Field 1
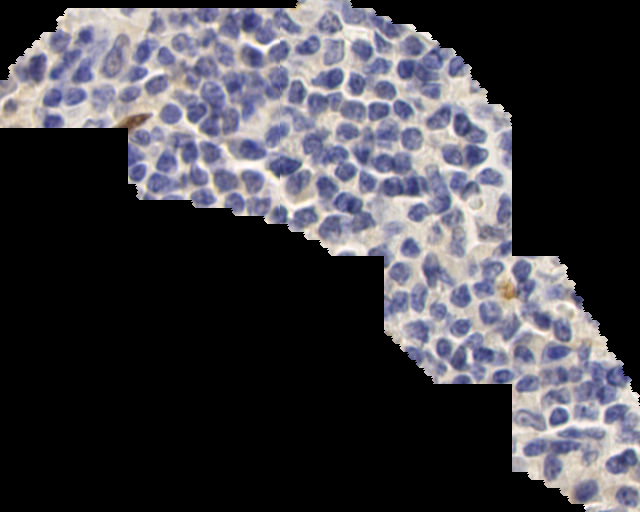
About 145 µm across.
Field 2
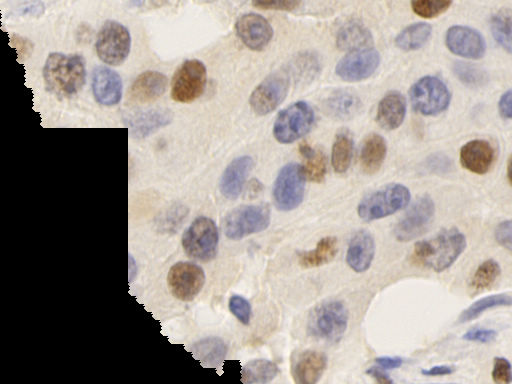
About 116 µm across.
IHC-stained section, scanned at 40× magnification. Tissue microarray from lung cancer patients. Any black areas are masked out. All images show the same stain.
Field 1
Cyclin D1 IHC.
Predominantly immune cells.
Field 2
Tumor tissue.